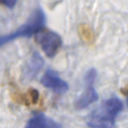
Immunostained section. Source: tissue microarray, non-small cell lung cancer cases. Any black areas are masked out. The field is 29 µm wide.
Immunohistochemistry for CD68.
The region was marked as alveolar tissue.